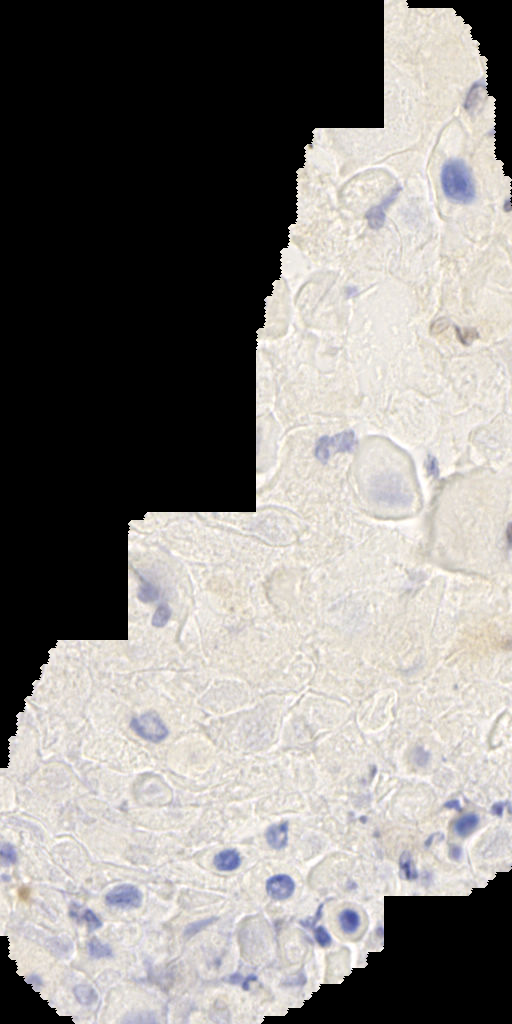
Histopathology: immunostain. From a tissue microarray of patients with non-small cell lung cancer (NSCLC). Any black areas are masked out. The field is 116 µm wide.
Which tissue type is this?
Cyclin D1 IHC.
Necrotic tissue.